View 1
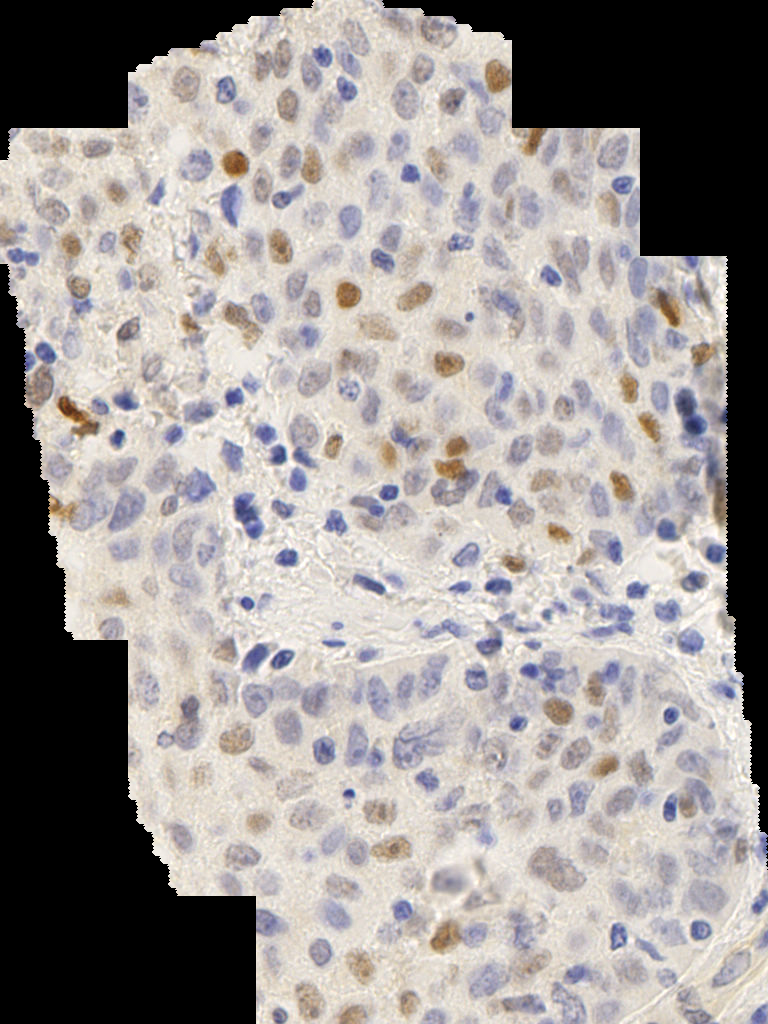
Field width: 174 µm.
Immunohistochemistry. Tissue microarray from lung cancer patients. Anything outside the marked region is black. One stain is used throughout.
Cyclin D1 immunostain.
{"tissue": "tumor"}
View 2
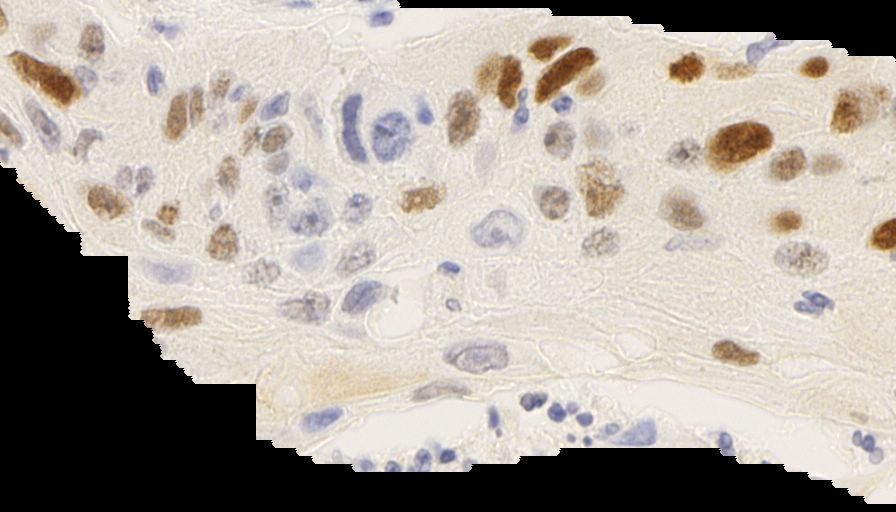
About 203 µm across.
{"tissue": "tumor"}
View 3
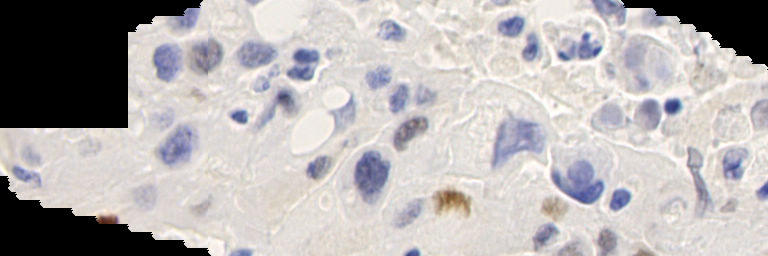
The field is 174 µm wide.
{"tissue": "stroma"}
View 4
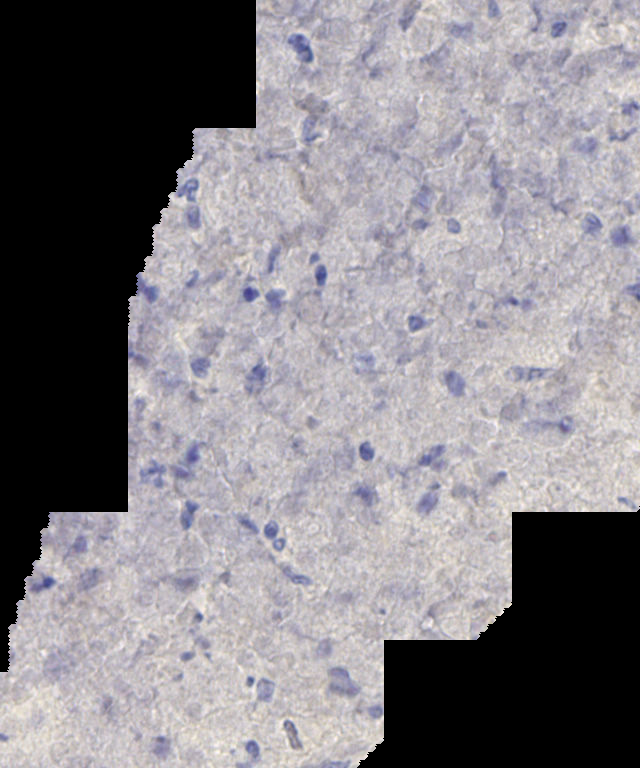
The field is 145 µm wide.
{"tissue": "necrosis"}
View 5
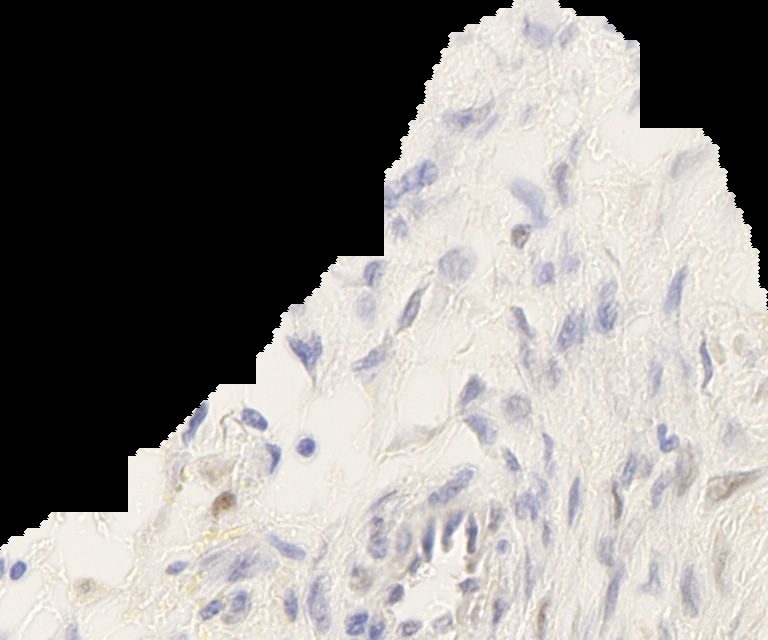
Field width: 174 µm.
{"tissue": "stroma"}